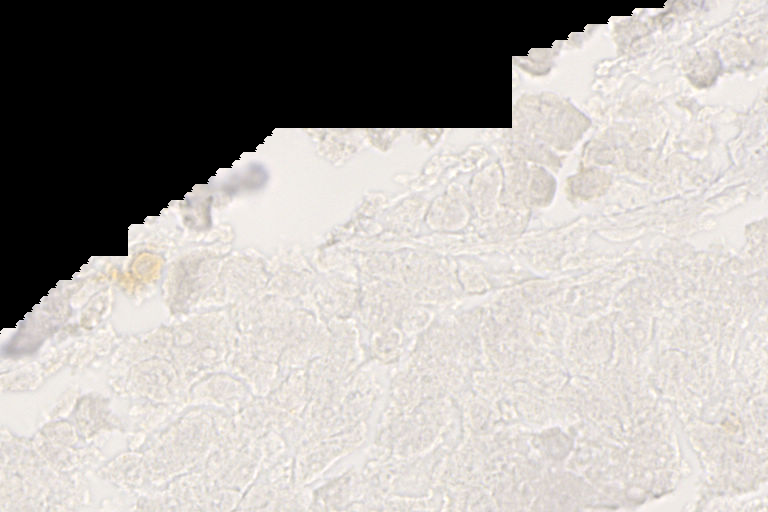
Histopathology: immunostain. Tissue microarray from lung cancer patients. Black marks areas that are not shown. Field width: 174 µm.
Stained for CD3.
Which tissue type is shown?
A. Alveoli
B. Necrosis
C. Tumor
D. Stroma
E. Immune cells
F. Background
B. Necrosis